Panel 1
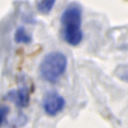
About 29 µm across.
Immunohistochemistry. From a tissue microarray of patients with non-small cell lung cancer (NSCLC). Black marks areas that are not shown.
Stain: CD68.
This field shows alveolar tissue.
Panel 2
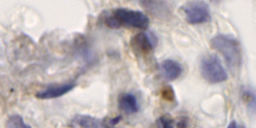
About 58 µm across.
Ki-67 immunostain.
This field shows alveolar tissue.
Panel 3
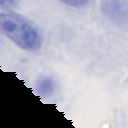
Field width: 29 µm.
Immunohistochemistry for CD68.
The region was marked as tumor.